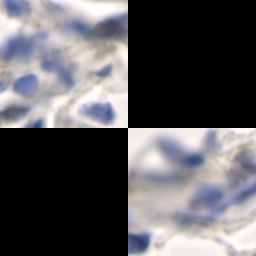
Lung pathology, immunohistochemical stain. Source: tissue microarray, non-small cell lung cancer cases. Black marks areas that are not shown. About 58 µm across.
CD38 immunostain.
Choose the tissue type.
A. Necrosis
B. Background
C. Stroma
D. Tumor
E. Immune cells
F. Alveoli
F. Alveoli